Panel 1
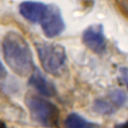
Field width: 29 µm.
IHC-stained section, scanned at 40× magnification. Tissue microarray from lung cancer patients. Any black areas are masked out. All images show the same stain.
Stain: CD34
Tissue: alveoli
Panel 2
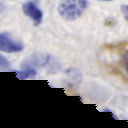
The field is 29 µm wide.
Tissue: alveoli
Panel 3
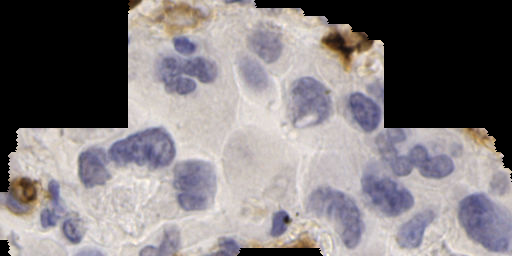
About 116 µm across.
Tissue: tumor
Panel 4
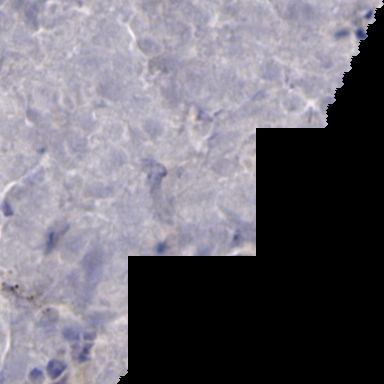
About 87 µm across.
Tissue: necrosis
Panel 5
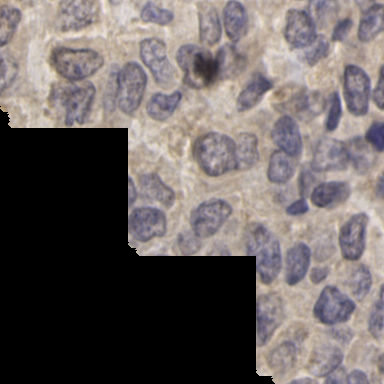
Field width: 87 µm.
Tissue: tumor
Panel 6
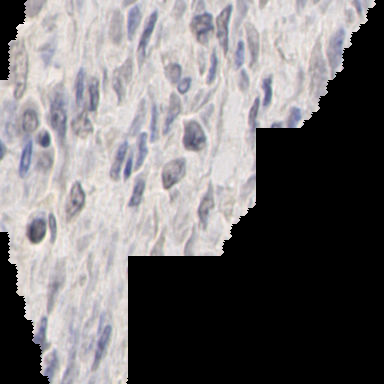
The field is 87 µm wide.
Tissue: stroma